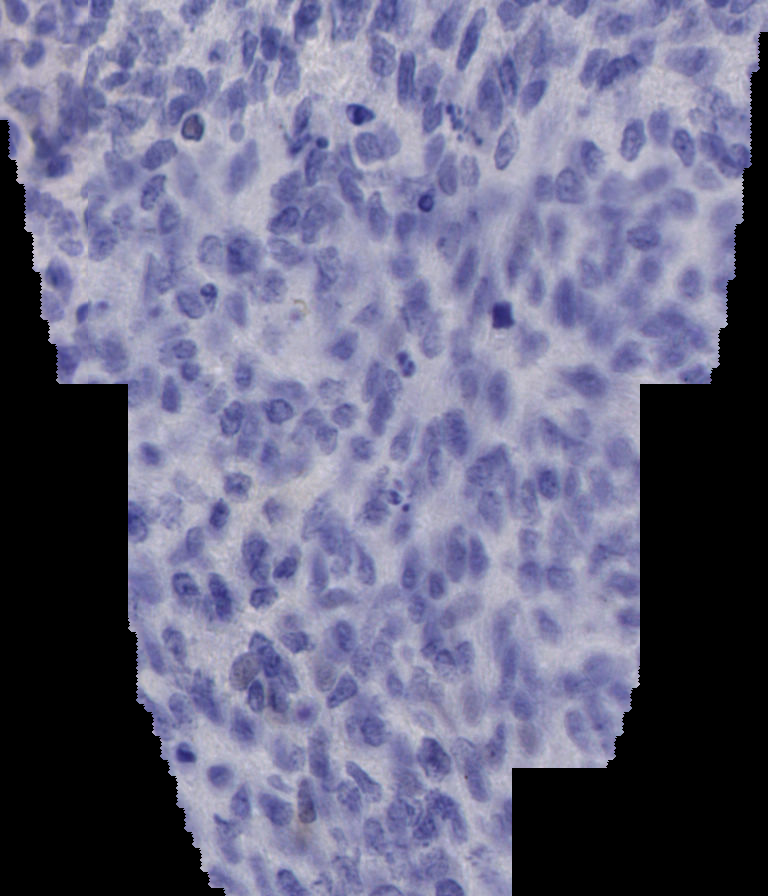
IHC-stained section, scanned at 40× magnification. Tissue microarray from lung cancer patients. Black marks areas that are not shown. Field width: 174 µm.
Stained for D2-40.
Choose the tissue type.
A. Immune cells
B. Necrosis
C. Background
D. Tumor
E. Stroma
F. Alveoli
D. Tumor